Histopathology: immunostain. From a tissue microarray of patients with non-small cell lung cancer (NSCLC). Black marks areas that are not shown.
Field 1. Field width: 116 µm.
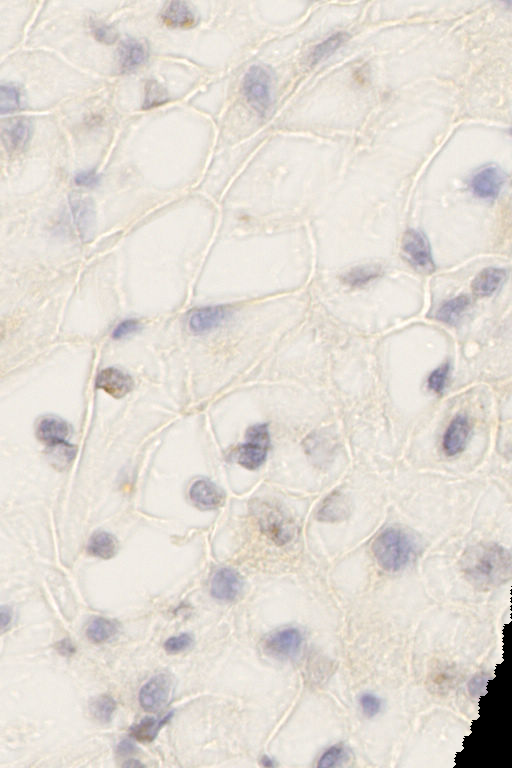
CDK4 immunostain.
{"tissue": "tumor"}
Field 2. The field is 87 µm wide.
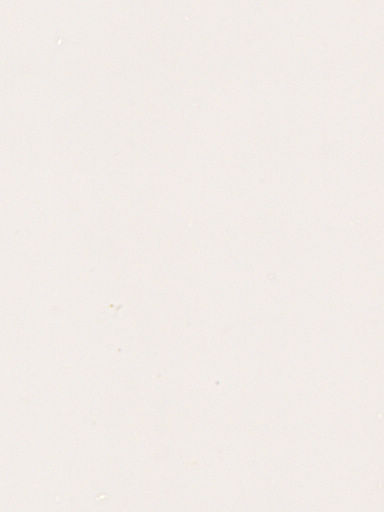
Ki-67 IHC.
{"tissue": "background"}
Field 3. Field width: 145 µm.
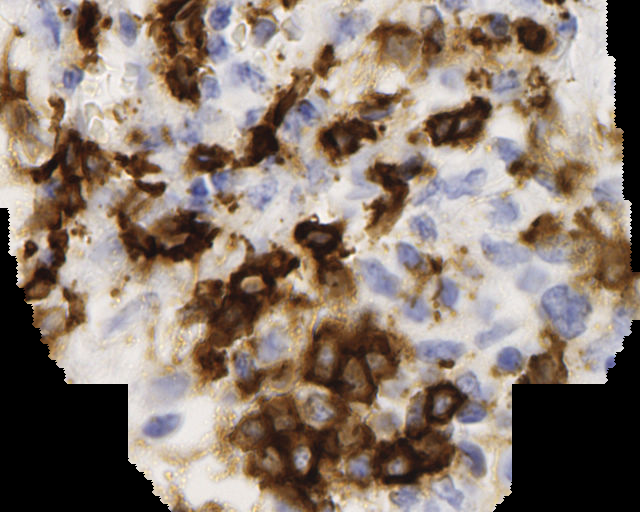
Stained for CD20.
{"tissue": "immune cells"}
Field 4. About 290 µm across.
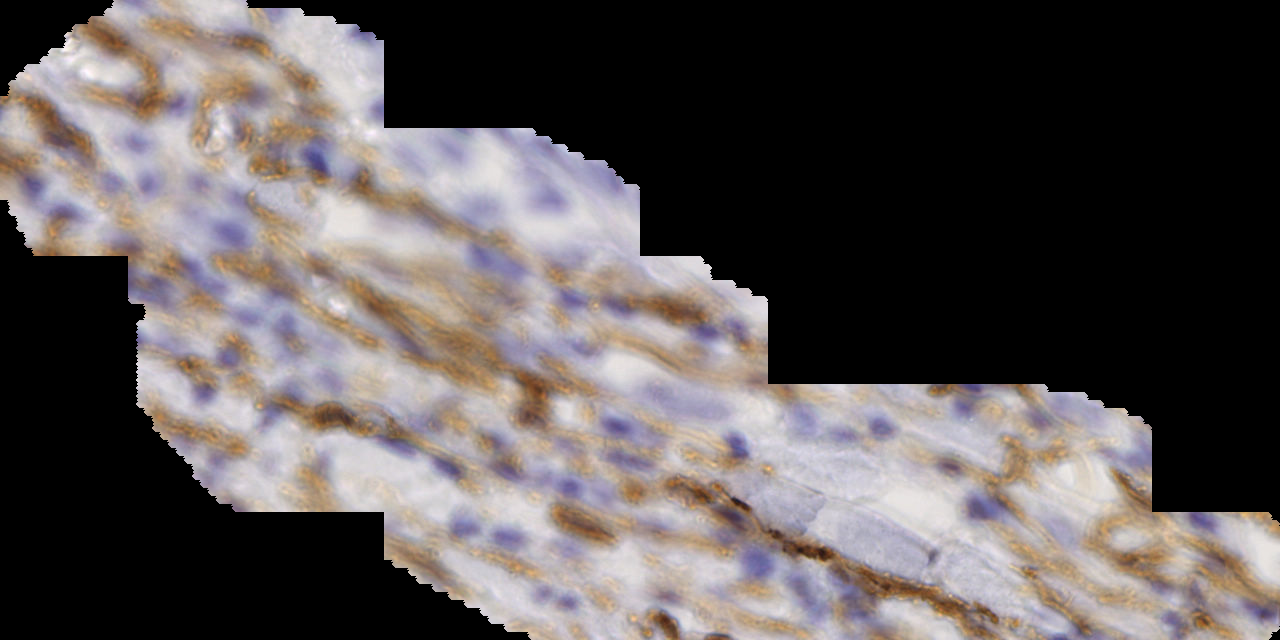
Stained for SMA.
{"tissue": "stroma"}